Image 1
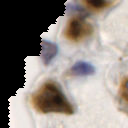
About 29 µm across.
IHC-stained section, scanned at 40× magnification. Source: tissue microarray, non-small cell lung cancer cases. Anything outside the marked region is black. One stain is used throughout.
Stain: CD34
Tissue: alveoli
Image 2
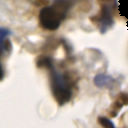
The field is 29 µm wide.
Tissue: alveoli